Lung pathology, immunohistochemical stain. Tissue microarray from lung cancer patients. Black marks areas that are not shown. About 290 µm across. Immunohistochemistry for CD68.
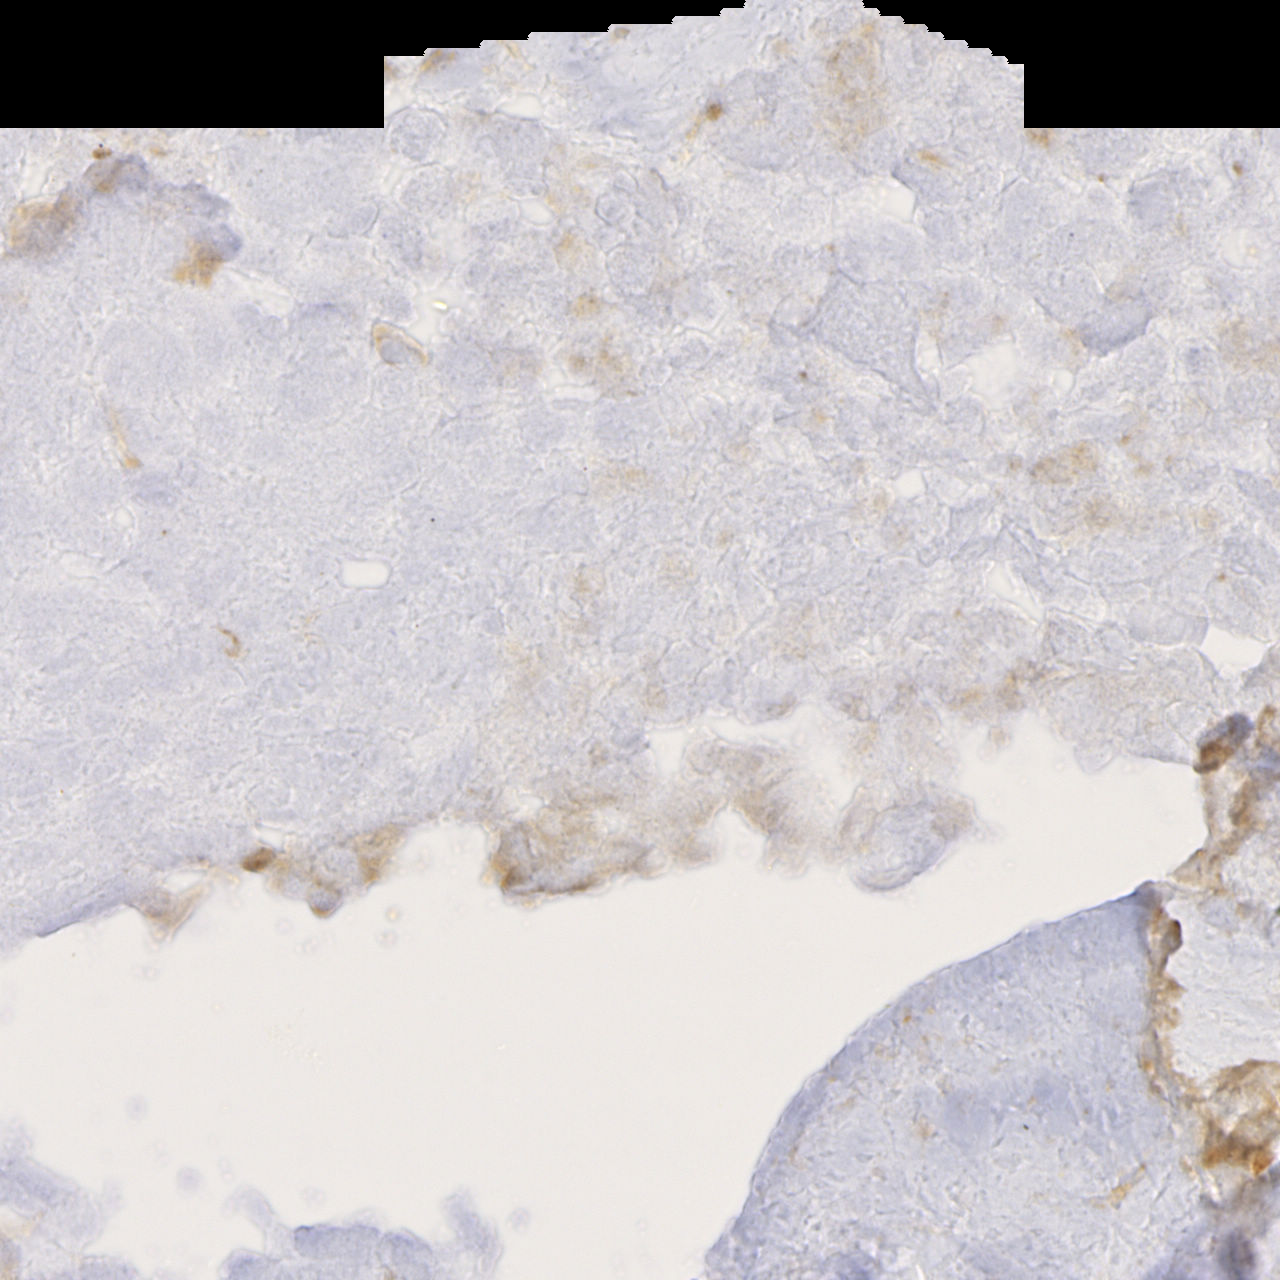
Tissue: necrosis